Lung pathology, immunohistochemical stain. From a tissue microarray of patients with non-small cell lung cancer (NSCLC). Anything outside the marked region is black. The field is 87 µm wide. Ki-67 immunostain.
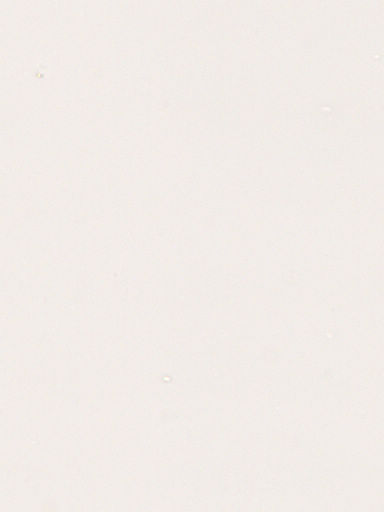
Background.